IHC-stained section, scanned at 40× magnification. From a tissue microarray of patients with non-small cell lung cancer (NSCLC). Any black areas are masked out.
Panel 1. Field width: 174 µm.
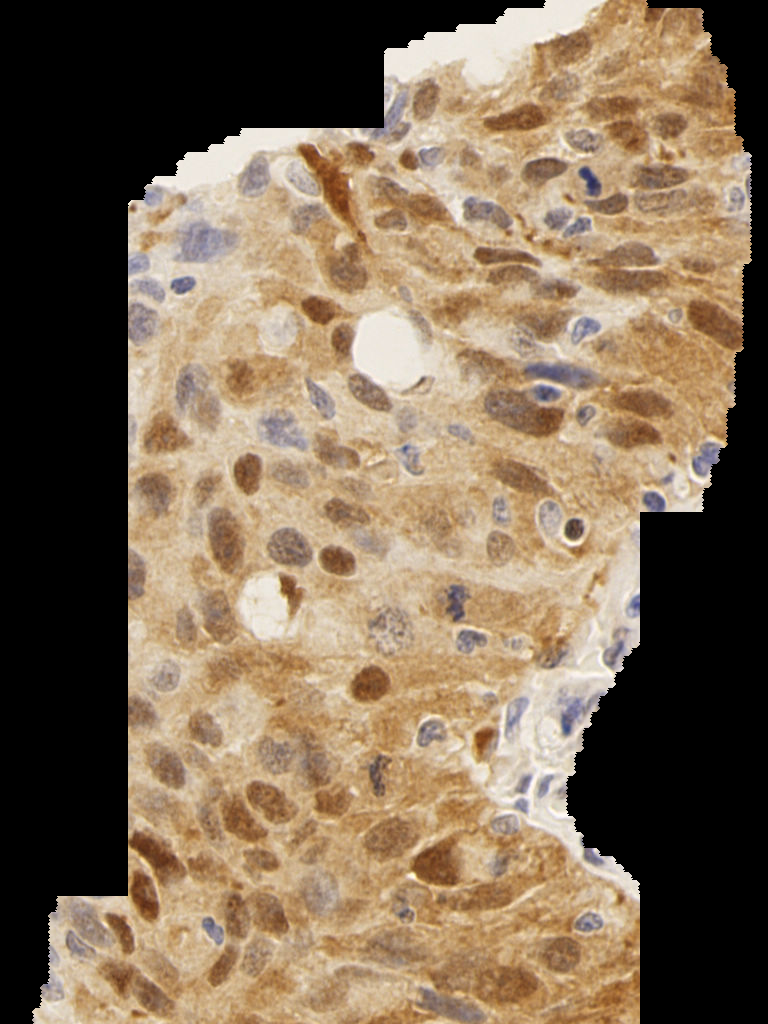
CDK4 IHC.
This field shows tumor tissue.
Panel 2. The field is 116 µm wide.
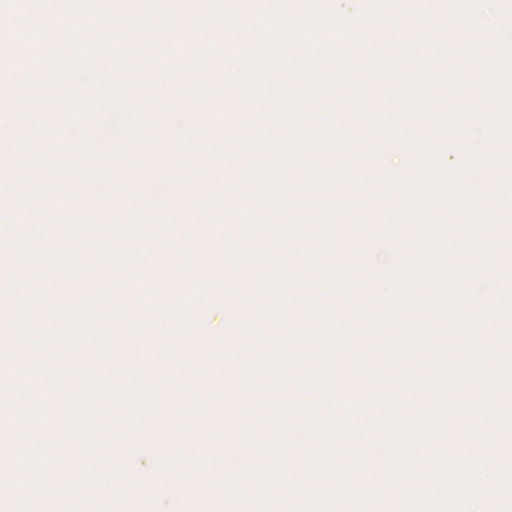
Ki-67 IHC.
Background.
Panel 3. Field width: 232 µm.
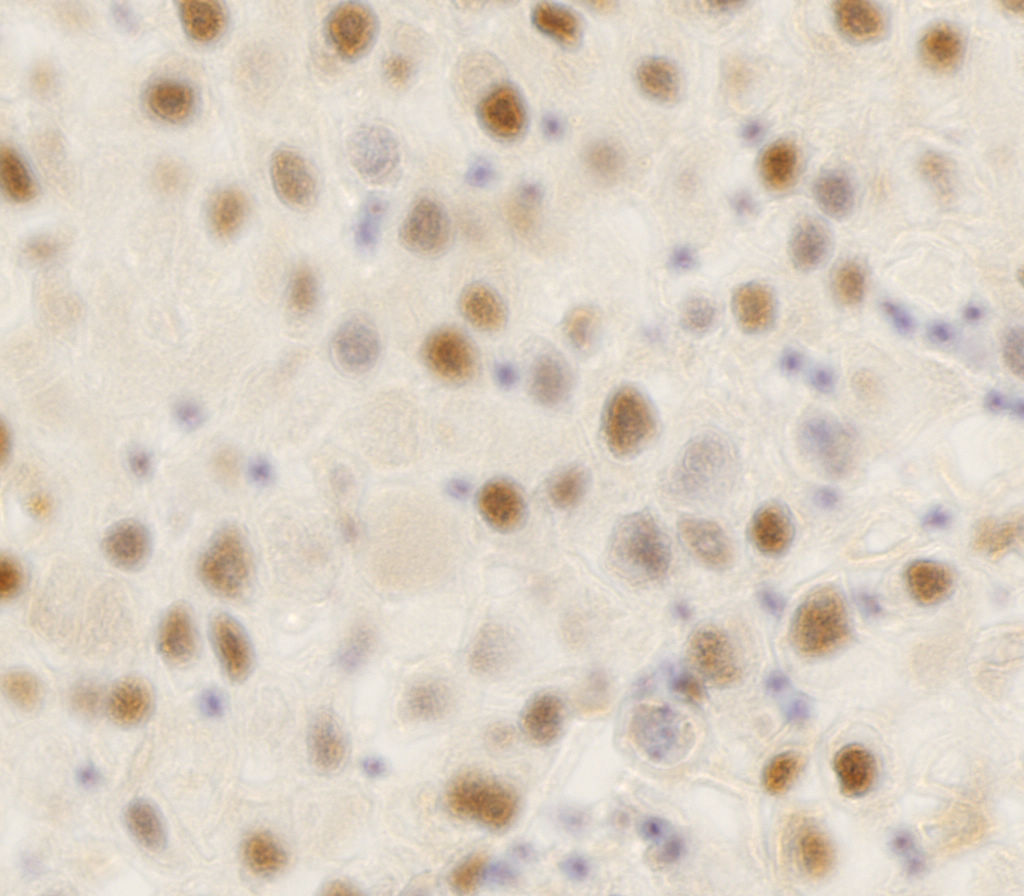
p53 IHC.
Tissue type: tumor tissue.